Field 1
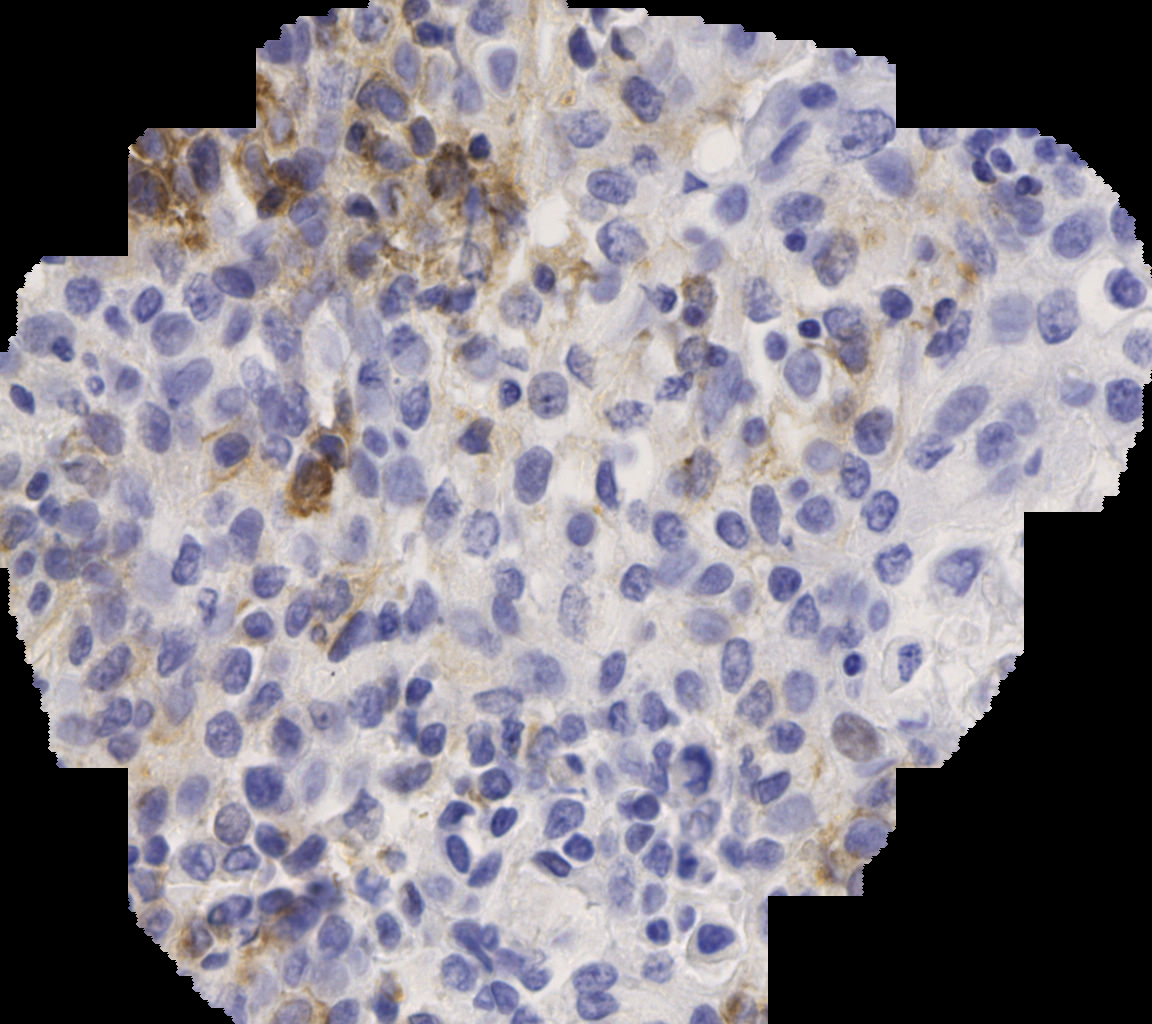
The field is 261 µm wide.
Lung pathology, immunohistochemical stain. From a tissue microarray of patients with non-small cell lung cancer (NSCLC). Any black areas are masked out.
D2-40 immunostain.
{"tissue": "tumor"}
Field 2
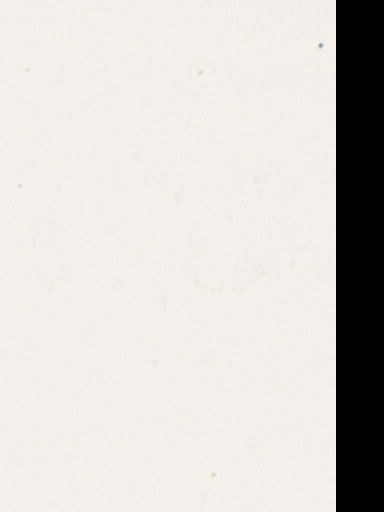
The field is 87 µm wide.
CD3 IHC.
{"tissue": "background"}
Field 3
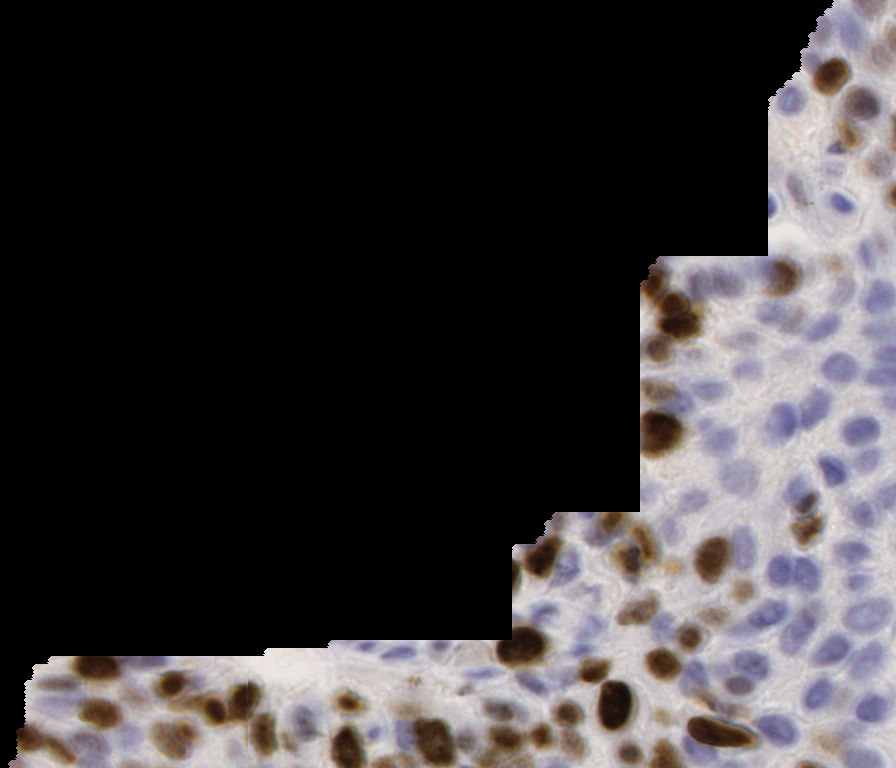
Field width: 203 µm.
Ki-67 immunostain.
{"tissue": "tumor"}
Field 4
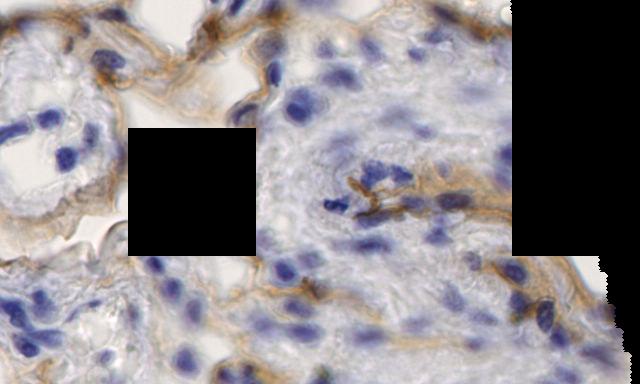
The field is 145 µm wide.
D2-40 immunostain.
{"tissue": "alveoli"}
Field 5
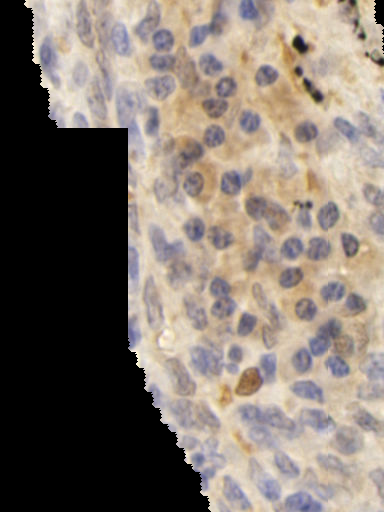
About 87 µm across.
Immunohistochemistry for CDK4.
{"tissue": "stroma"}